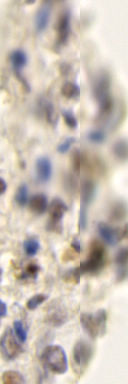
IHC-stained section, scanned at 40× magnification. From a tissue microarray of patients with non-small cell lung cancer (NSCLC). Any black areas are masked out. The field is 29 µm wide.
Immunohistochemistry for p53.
Predominantly alveoli.